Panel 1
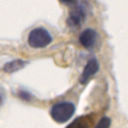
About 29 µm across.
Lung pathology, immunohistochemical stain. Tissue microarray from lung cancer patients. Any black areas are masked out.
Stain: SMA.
The field consists mainly of alveoli.
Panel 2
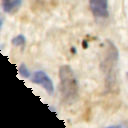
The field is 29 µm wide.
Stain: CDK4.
The field consists mainly of alveoli.
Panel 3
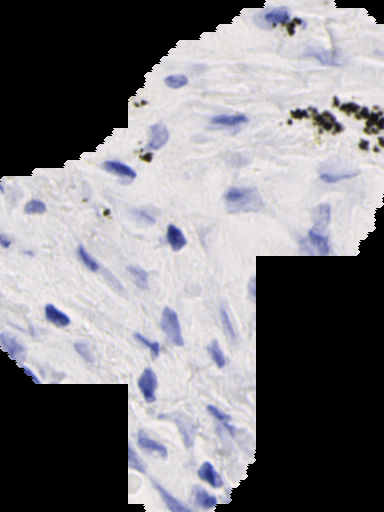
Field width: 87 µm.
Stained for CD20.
This field shows stroma.
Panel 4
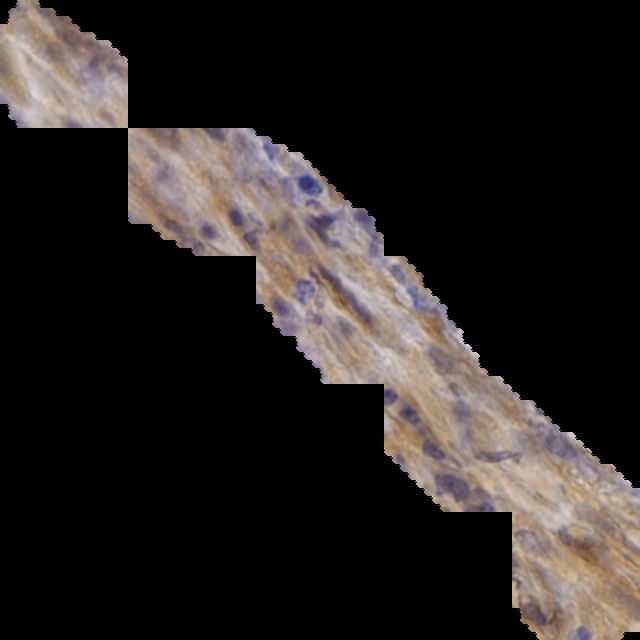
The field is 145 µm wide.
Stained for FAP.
Stroma.
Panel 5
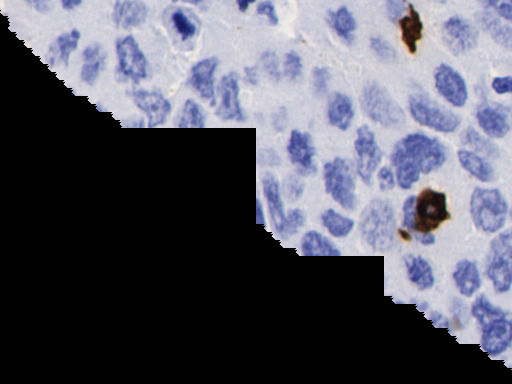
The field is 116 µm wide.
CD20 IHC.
This field shows tumor tissue.
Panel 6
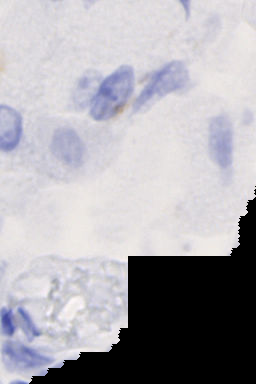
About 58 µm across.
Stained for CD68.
Predominantly tumor tissue.